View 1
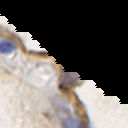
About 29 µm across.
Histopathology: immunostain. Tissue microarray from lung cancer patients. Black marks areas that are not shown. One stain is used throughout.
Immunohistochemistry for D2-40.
This field shows alveoli.
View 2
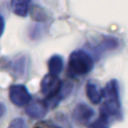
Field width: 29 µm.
The field consists mainly of alveoli.
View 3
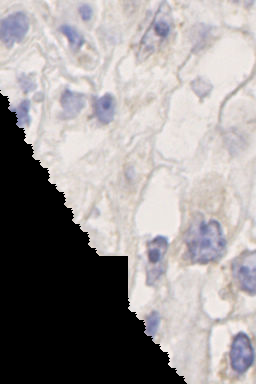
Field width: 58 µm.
The region was marked as tumor tissue.